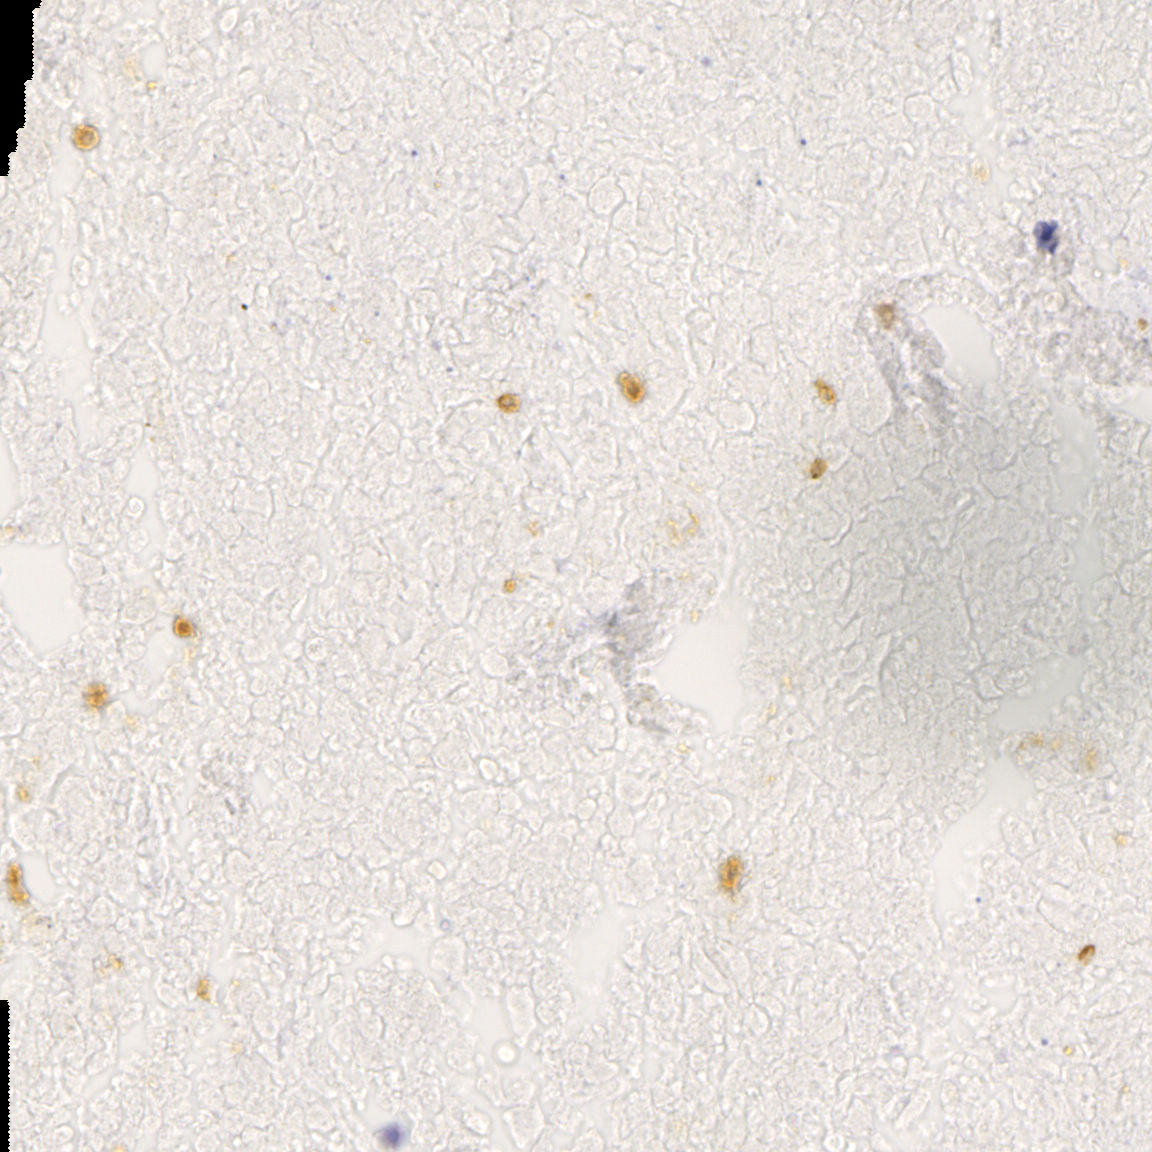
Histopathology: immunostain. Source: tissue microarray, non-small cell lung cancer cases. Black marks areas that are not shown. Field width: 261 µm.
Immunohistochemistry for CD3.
The field consists mainly of necrotic tissue.